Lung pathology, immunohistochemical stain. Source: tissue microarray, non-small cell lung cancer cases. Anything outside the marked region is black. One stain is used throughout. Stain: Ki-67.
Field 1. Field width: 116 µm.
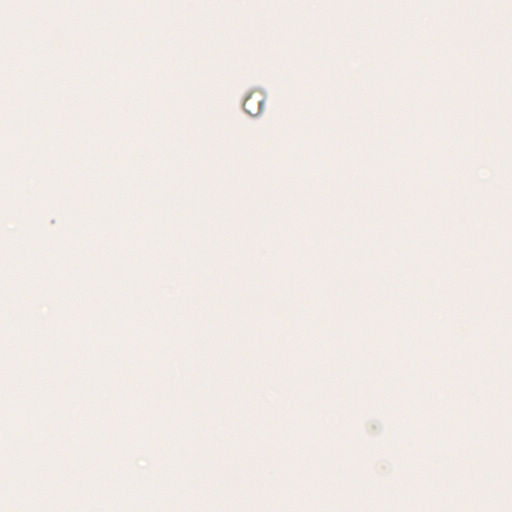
Tissue type: background.
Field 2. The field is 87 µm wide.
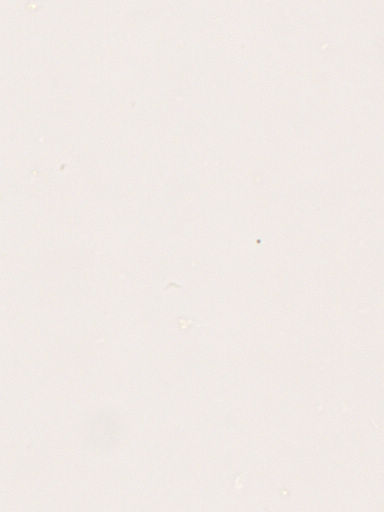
Tissue type: background.